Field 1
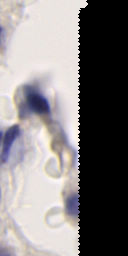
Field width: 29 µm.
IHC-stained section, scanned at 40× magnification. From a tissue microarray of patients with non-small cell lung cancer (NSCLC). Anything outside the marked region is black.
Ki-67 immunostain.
This field shows alveoli.
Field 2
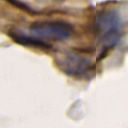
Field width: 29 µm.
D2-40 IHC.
Predominantly alveoli.
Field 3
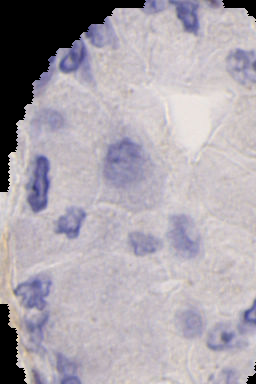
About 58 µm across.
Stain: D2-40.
Tumor tissue.
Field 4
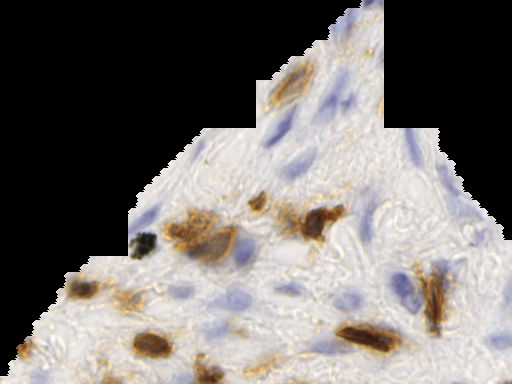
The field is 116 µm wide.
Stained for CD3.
Tissue type: stroma.